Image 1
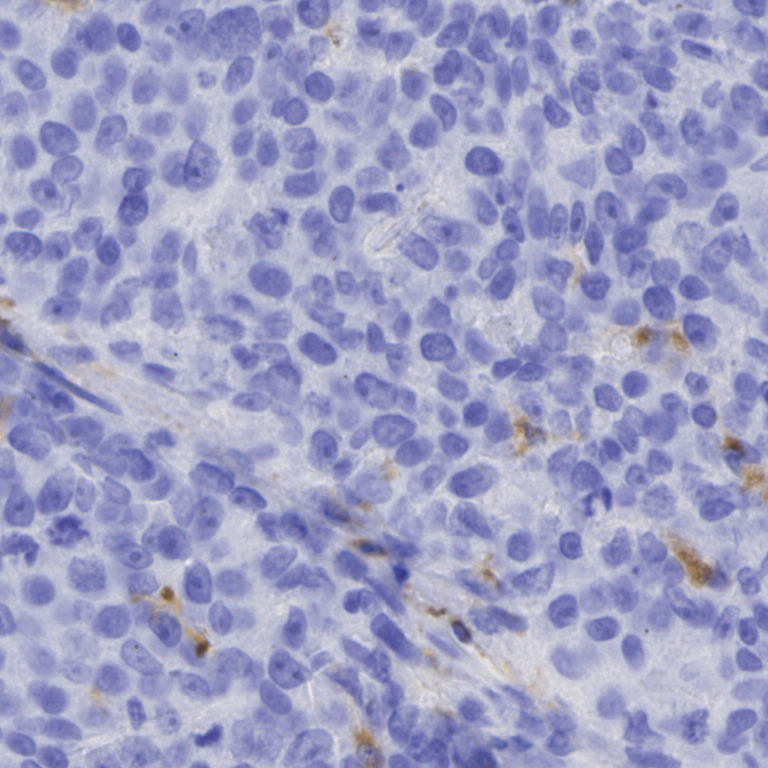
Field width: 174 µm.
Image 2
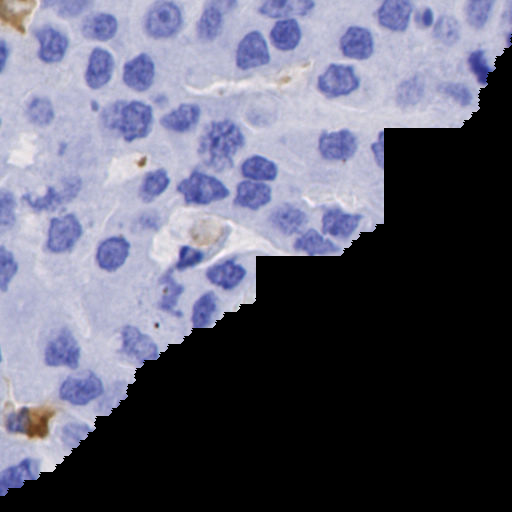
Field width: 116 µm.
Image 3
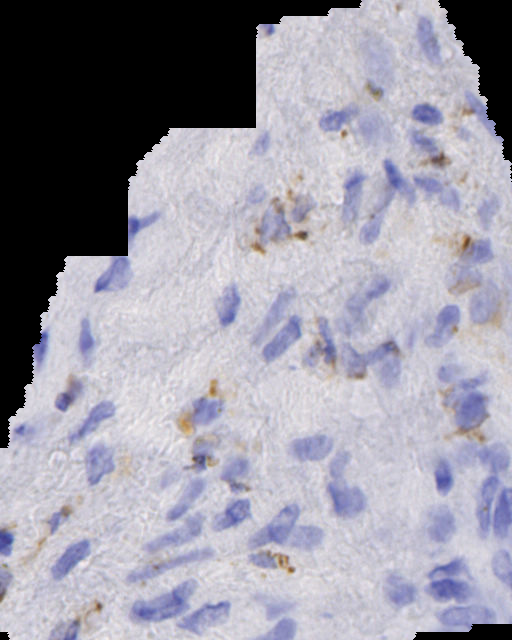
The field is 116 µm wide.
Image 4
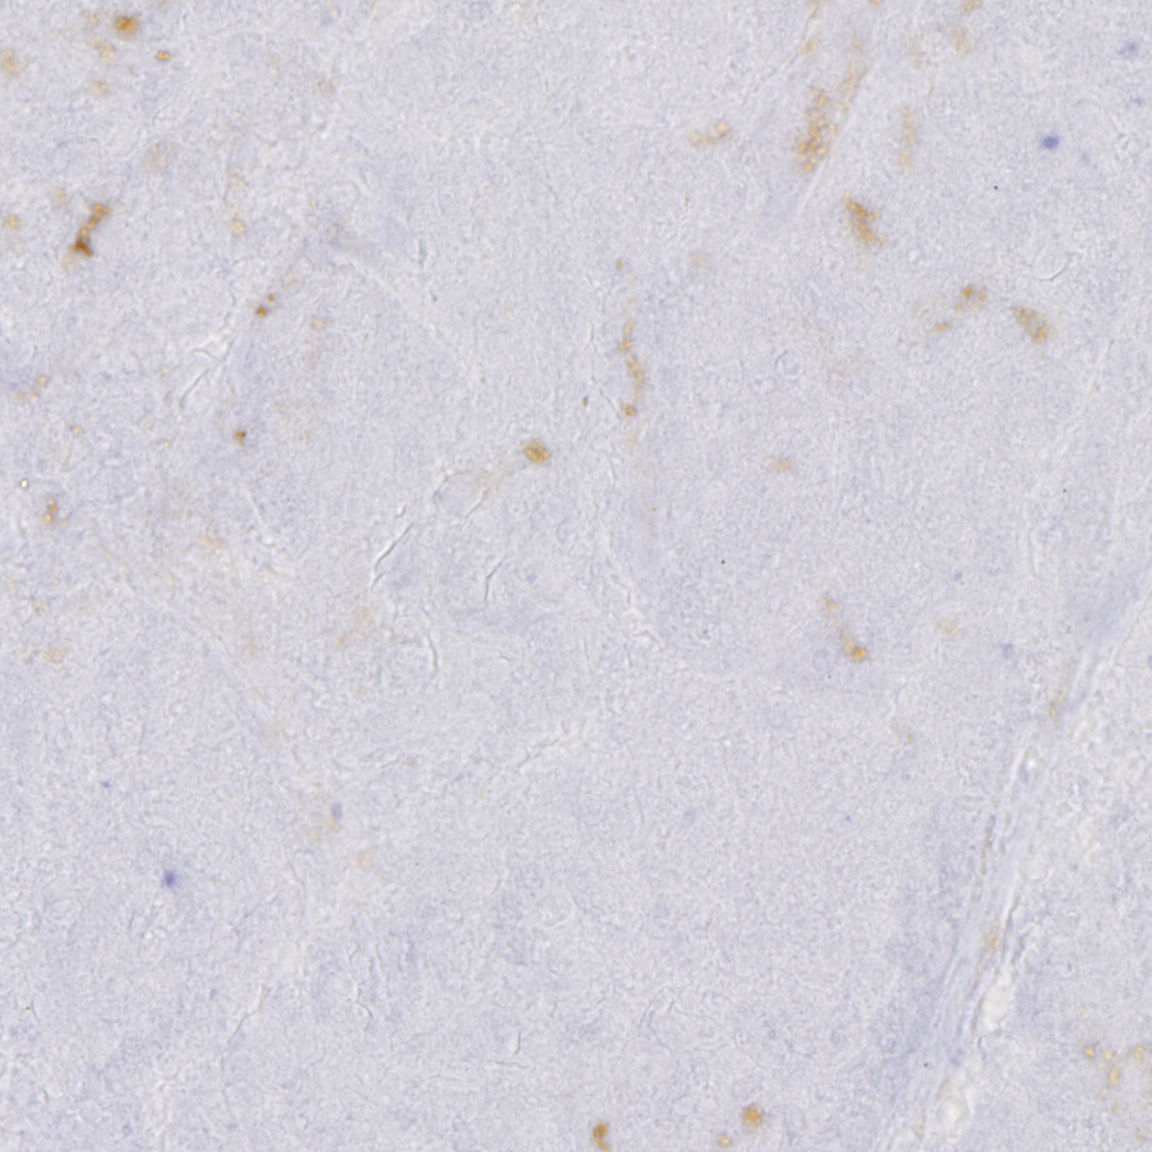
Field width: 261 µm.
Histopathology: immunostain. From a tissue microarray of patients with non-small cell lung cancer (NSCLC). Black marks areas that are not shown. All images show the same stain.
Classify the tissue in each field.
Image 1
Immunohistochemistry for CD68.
Tumor.
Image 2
Tumor.
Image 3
Stromal tissue.
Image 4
Necrosis.